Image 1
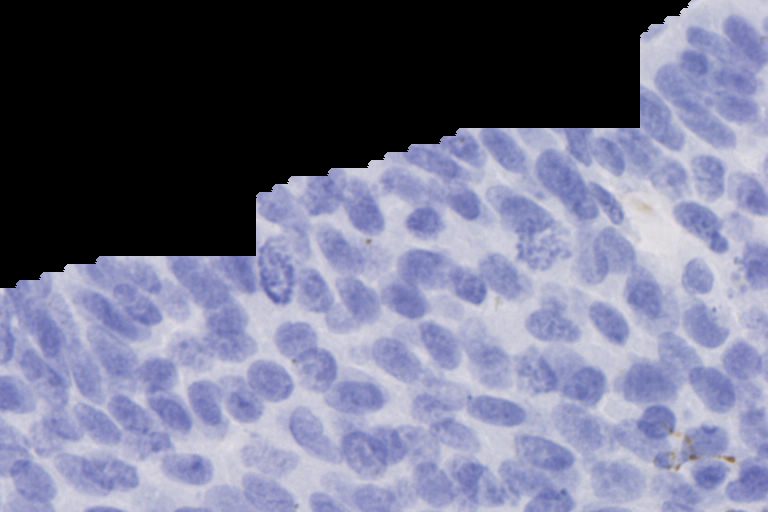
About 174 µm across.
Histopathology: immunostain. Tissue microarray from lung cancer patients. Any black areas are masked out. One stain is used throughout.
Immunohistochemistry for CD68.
Tumor cells.
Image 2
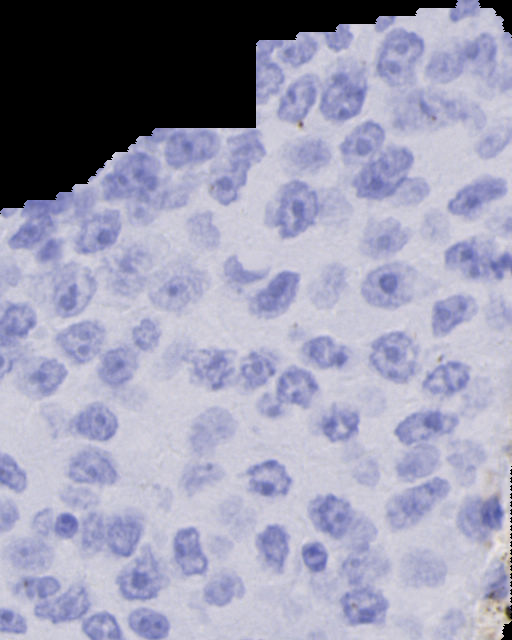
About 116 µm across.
The region was marked as tumor cells.
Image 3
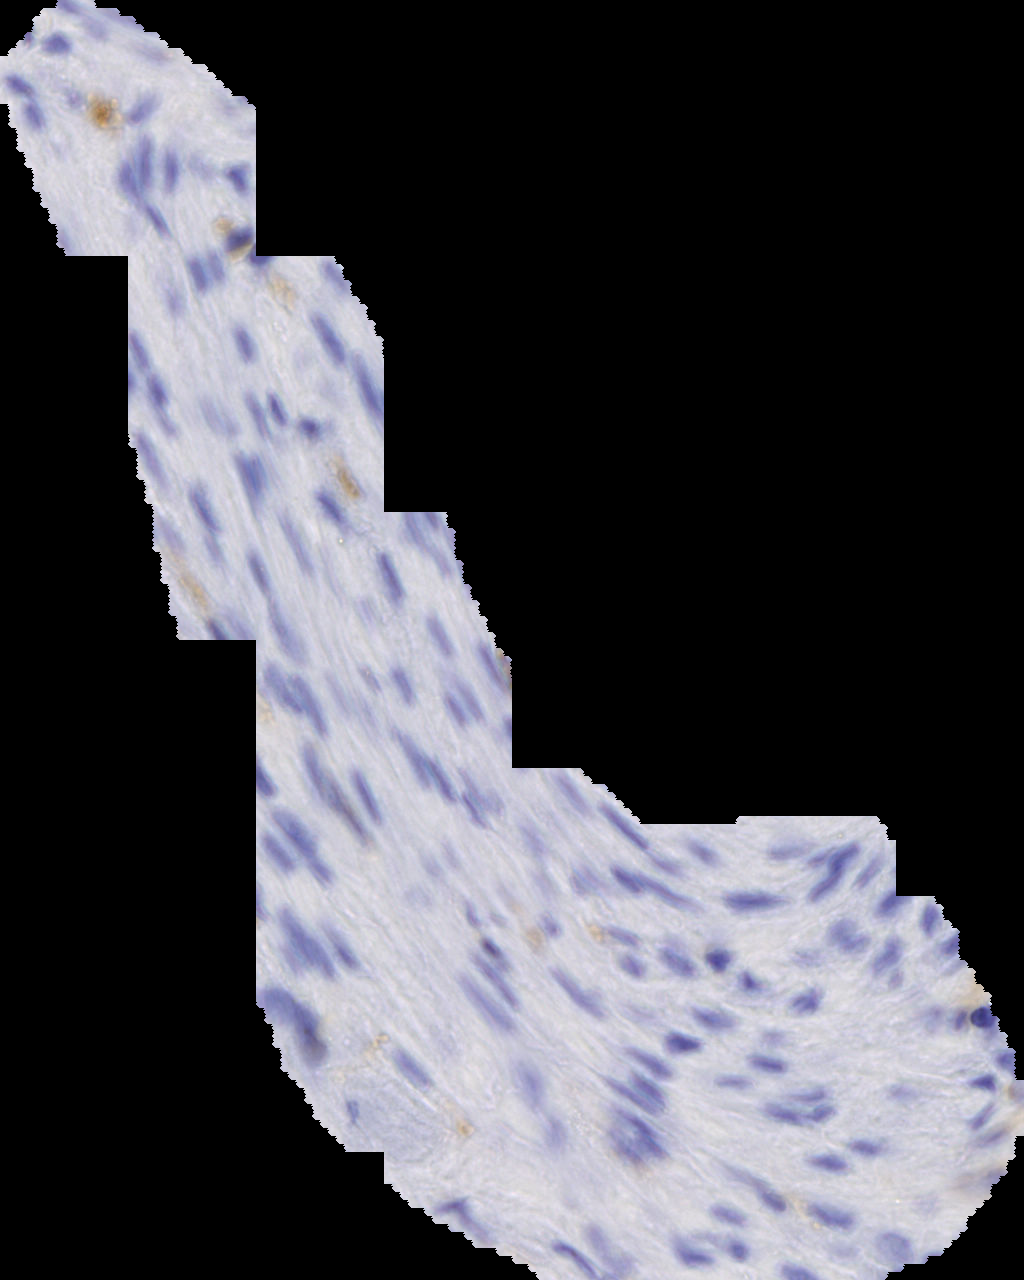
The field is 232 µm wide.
This field shows stromal tissue.